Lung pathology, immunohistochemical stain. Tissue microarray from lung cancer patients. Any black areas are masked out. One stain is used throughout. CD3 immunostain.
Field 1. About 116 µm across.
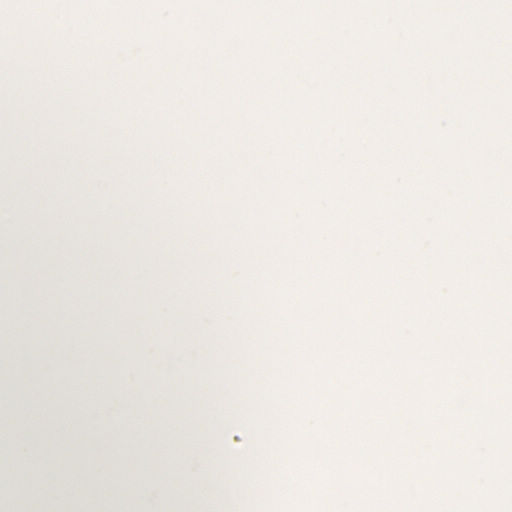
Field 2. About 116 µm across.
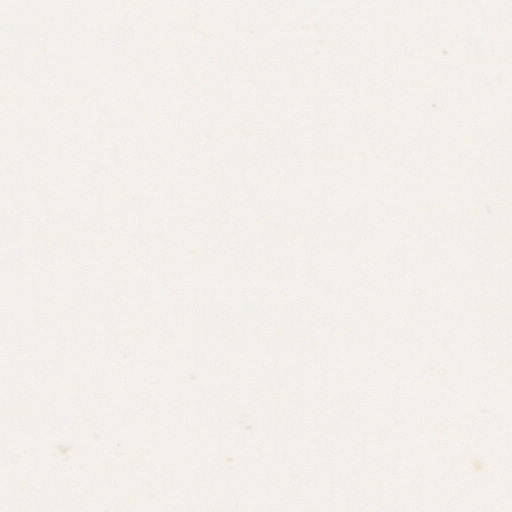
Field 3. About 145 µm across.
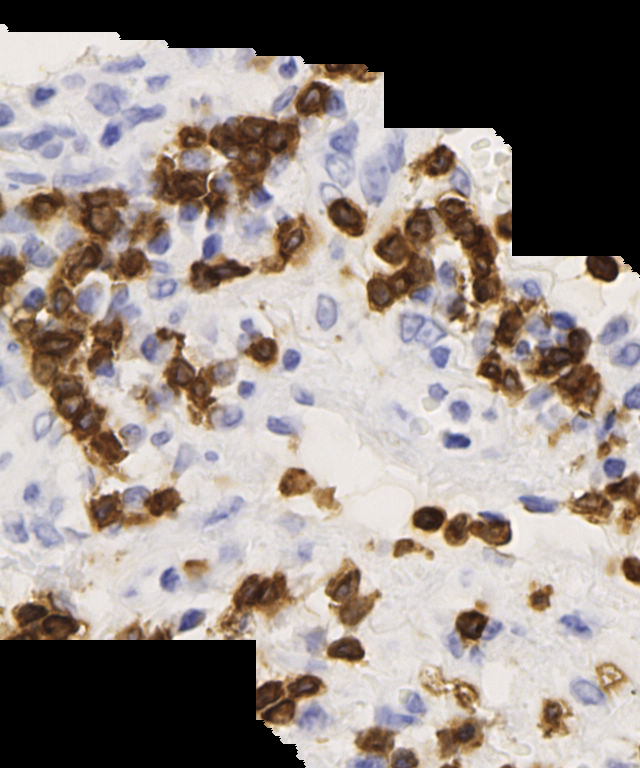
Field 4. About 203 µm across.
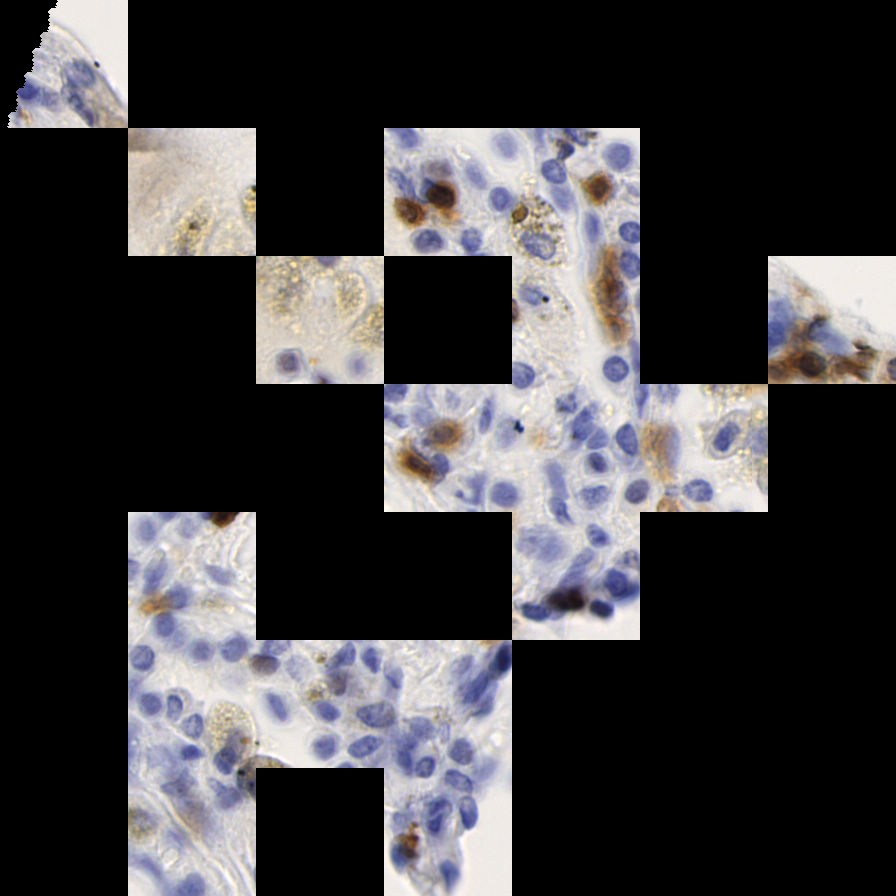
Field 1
Tissue type: background.
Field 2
Background.
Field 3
Predominantly immune cells.
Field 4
The region was marked as alveolar tissue.